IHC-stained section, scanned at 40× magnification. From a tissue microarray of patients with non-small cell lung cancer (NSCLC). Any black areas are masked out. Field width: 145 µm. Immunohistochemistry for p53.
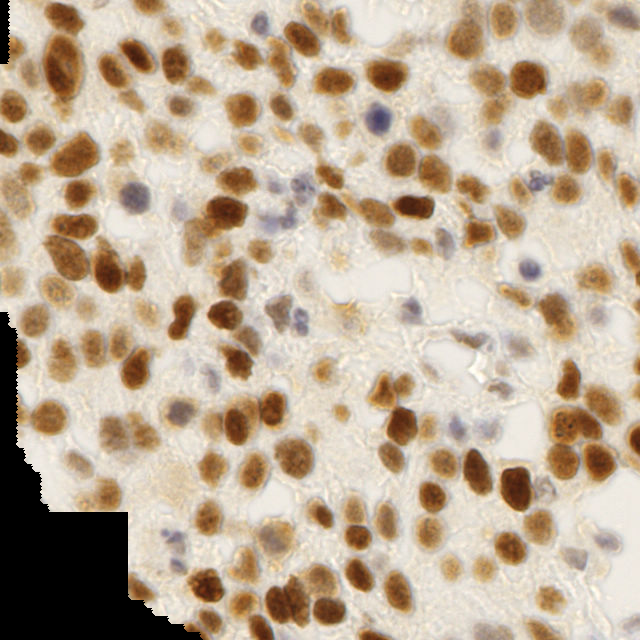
The field consists mainly of tumor.